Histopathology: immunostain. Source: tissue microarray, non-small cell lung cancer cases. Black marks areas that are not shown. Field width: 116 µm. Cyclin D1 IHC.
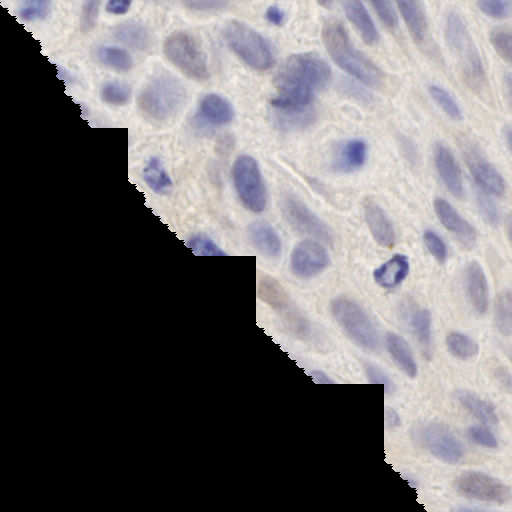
Tumor cells.